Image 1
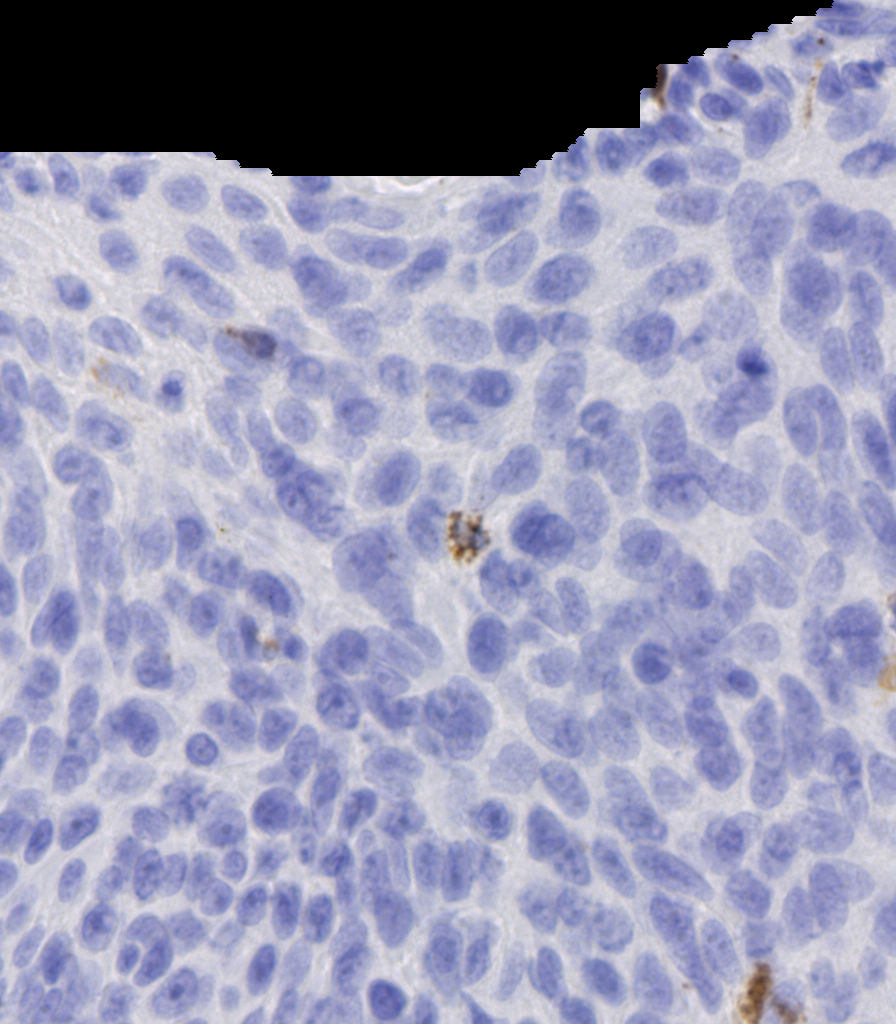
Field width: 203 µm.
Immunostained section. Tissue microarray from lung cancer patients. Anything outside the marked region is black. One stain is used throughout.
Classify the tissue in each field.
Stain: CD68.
Tumor cells.
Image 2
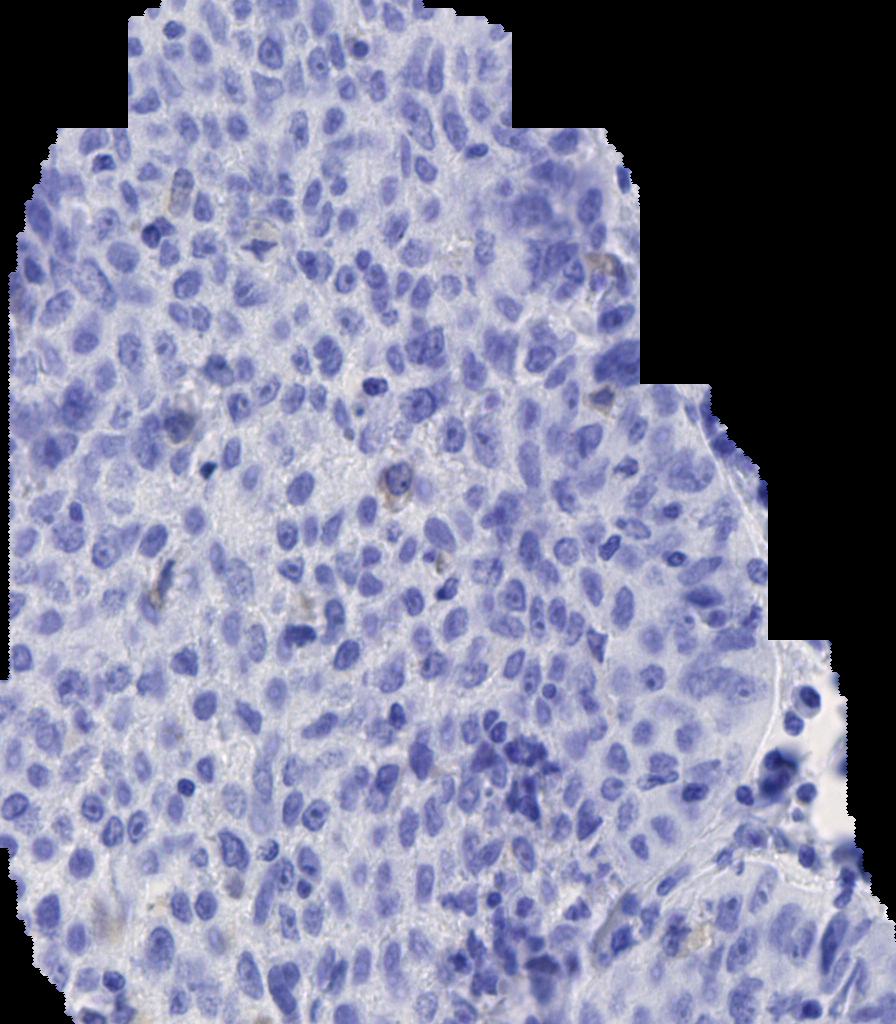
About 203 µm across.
Tumor cells.
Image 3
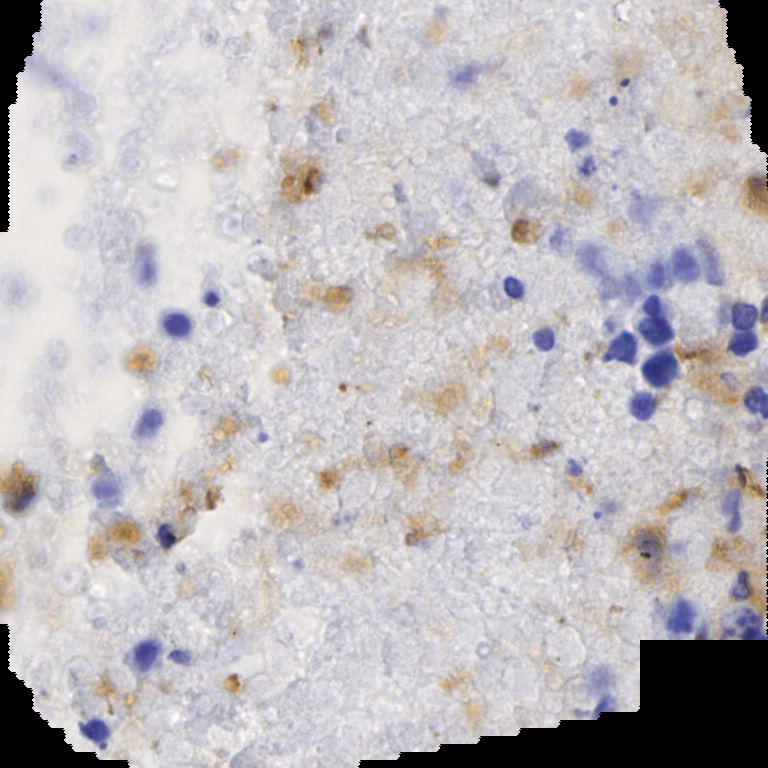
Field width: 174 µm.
Necrosis.